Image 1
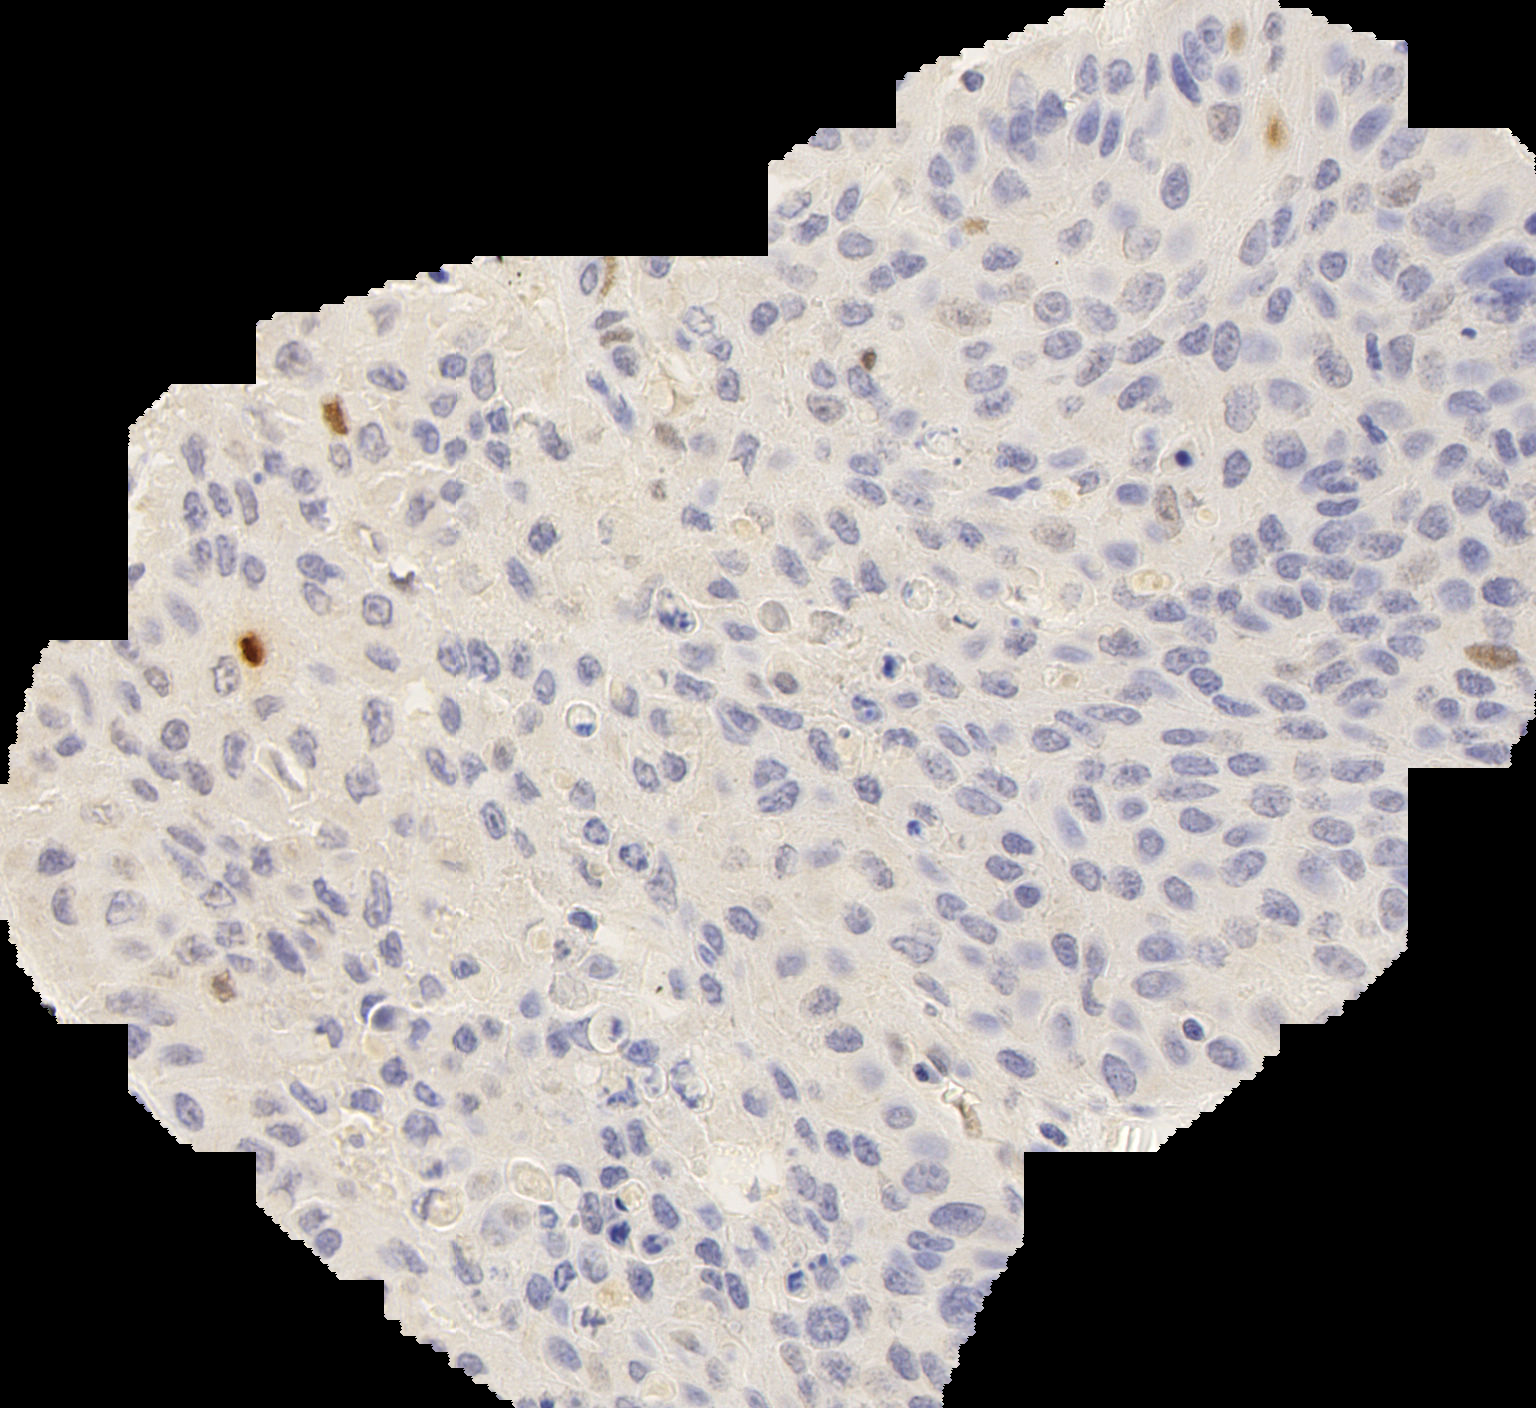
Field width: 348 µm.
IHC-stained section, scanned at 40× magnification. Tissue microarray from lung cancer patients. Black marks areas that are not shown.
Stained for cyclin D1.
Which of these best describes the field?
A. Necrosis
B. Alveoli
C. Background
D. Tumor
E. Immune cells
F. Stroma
D. Tumor
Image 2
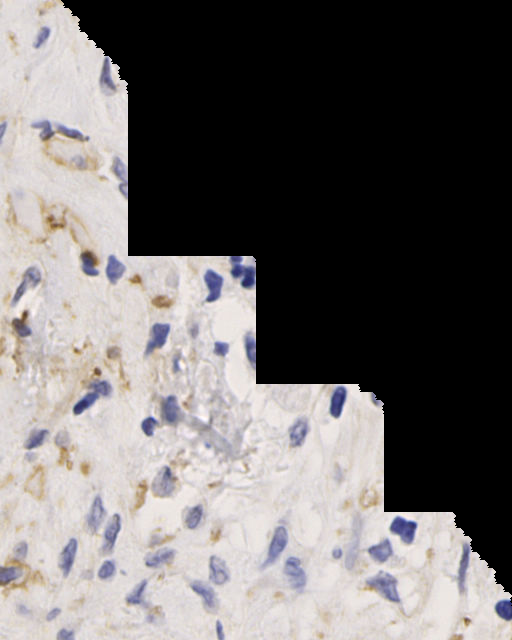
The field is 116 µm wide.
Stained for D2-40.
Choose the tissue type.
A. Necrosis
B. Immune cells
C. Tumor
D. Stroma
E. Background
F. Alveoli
D. Stroma